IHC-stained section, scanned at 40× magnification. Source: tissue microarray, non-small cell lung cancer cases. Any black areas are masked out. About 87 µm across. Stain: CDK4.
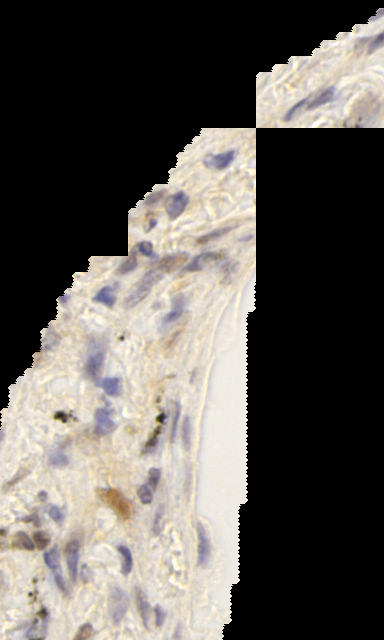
Tissue: stroma